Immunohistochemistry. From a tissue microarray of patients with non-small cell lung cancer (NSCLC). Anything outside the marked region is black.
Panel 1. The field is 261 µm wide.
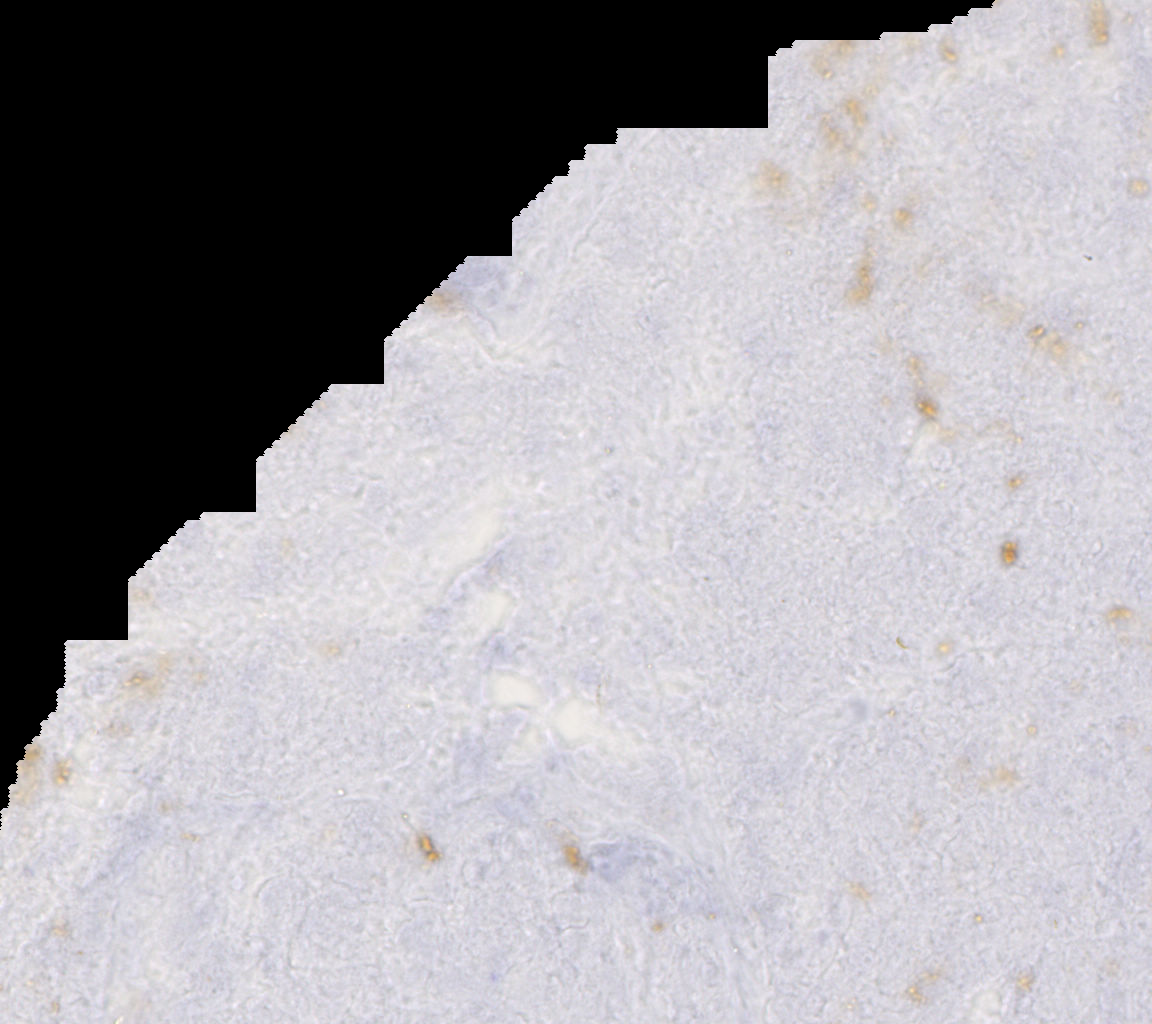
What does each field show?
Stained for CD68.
Necrotic tissue.
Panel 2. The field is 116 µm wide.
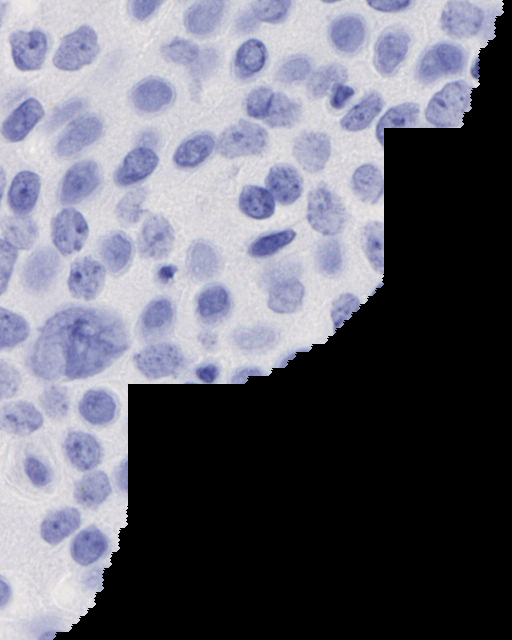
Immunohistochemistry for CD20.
Tumor tissue.
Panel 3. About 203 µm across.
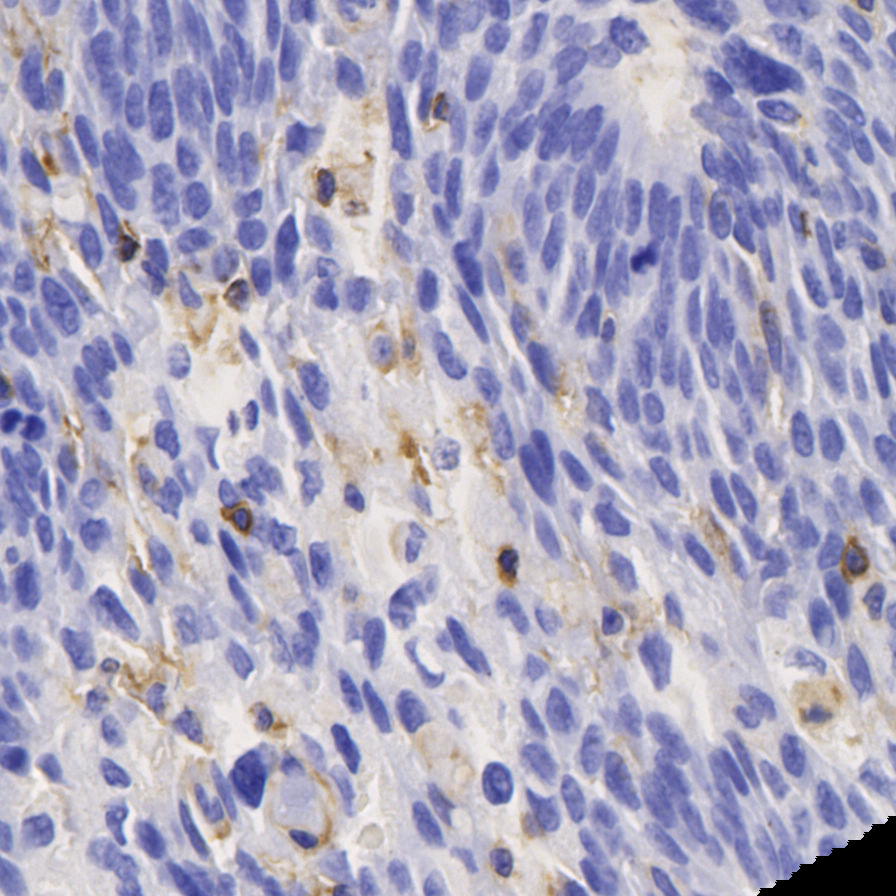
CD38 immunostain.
Tumor tissue.